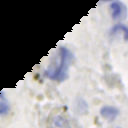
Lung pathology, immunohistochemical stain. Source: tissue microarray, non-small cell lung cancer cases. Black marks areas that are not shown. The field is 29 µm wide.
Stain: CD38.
The region was marked as alveoli.